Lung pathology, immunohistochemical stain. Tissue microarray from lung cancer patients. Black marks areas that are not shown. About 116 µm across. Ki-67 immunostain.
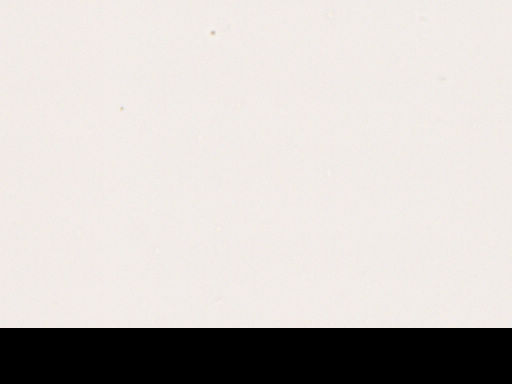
{"tissue": "background"}